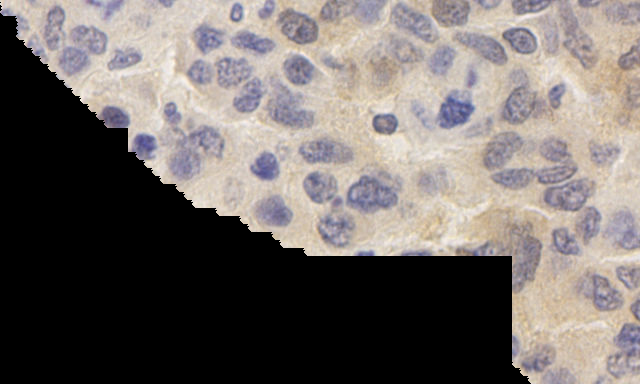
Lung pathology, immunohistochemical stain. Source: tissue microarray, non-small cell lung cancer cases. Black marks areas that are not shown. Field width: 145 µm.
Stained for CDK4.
The region was marked as tumor tissue.